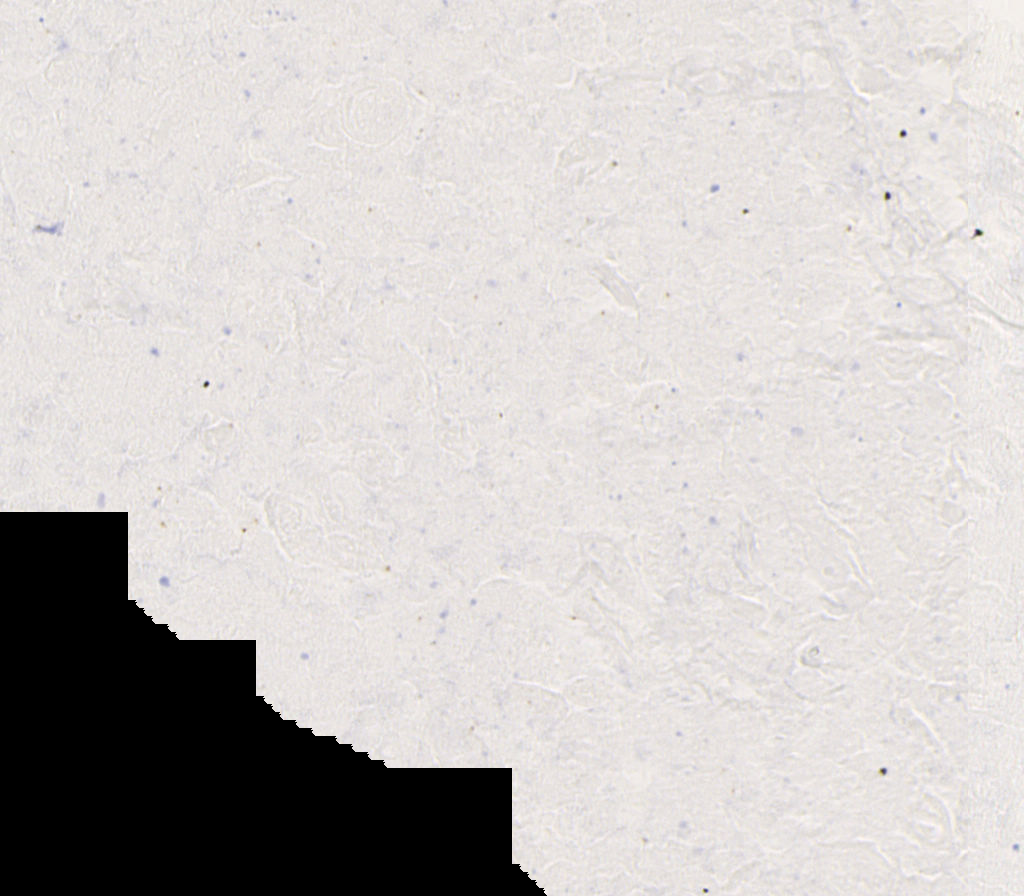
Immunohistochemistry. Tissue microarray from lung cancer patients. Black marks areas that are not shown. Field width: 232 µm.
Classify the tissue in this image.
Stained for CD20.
Necrosis.